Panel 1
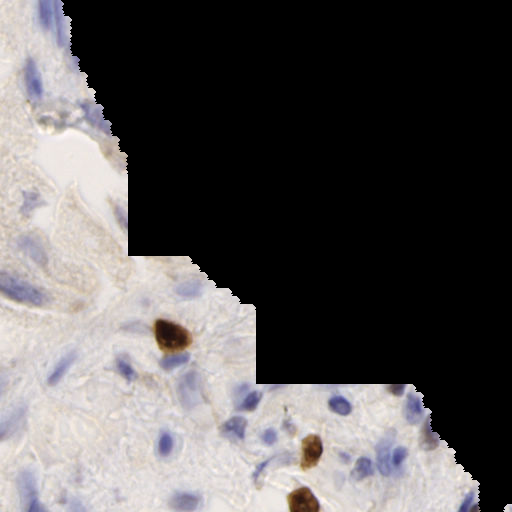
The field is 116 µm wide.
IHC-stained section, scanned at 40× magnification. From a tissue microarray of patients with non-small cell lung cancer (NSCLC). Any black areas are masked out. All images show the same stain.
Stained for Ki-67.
Tissue type: tumor.
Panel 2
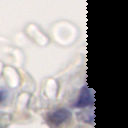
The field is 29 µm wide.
Tissue type: alveolar tissue.
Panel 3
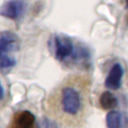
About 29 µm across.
Alveolar tissue.
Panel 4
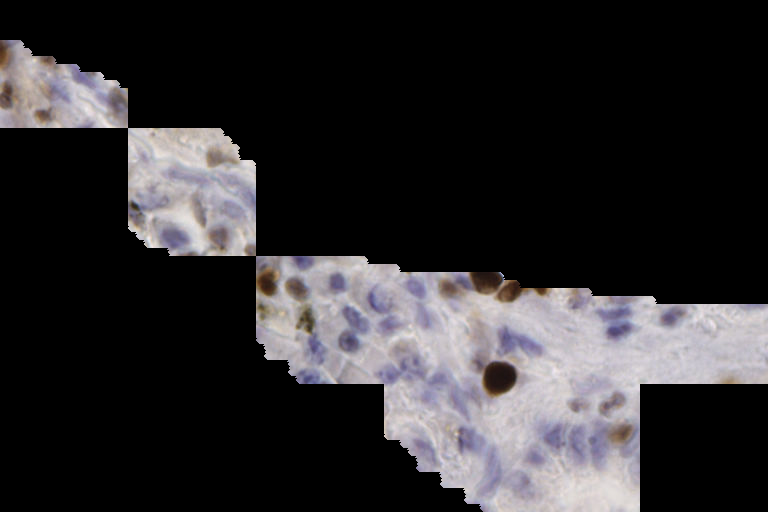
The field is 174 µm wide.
Stromal tissue.
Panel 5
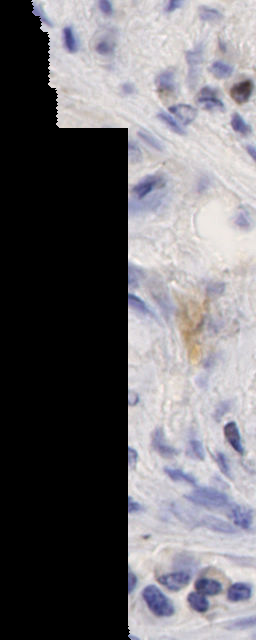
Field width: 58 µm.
Stromal tissue.
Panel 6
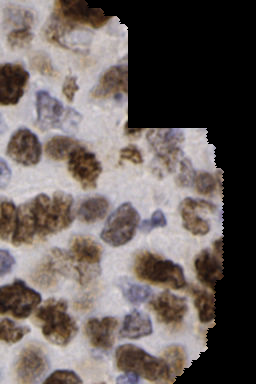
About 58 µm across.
Tissue type: tumor.